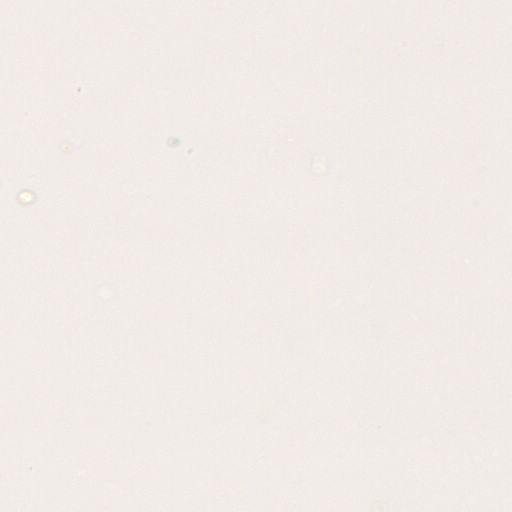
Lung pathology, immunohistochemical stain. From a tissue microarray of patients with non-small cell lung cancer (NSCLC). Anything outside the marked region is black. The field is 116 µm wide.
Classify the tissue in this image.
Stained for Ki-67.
Background.